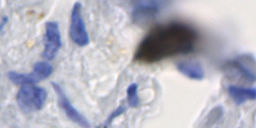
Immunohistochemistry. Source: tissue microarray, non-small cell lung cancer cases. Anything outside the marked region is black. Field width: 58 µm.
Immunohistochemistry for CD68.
Alveoli.